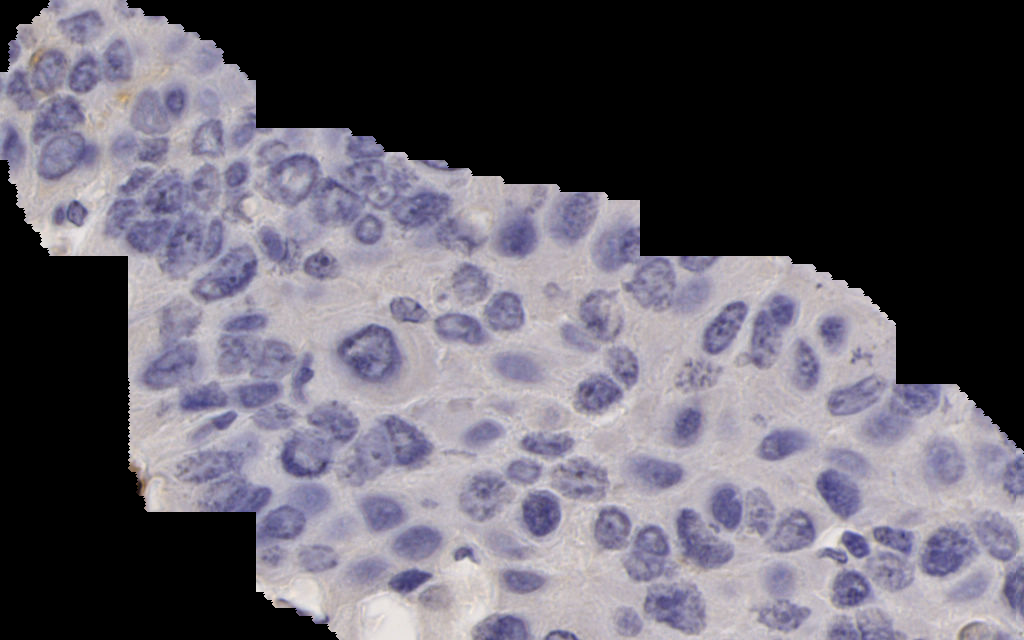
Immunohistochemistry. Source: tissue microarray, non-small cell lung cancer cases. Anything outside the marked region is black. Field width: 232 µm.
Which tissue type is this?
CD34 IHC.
Tumor tissue.